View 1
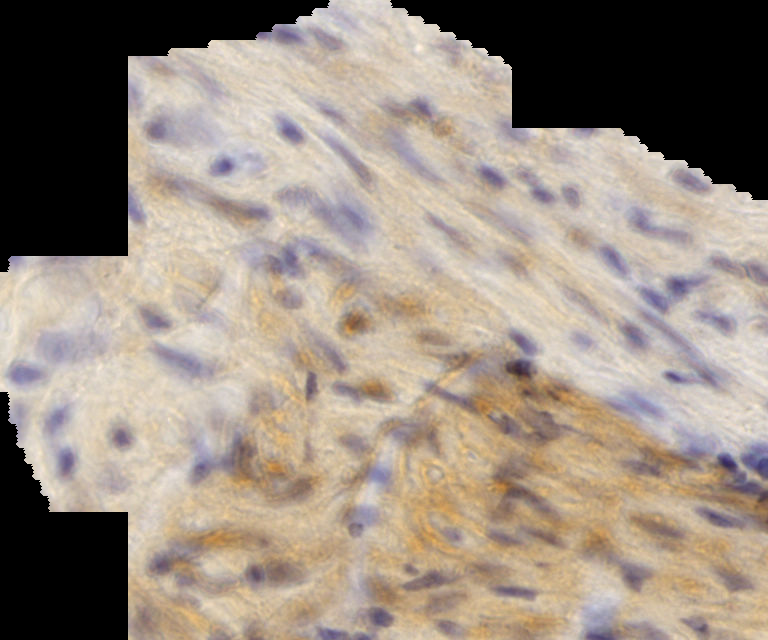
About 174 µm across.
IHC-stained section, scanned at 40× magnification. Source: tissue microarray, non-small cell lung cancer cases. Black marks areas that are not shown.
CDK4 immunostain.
The region was marked as stroma.
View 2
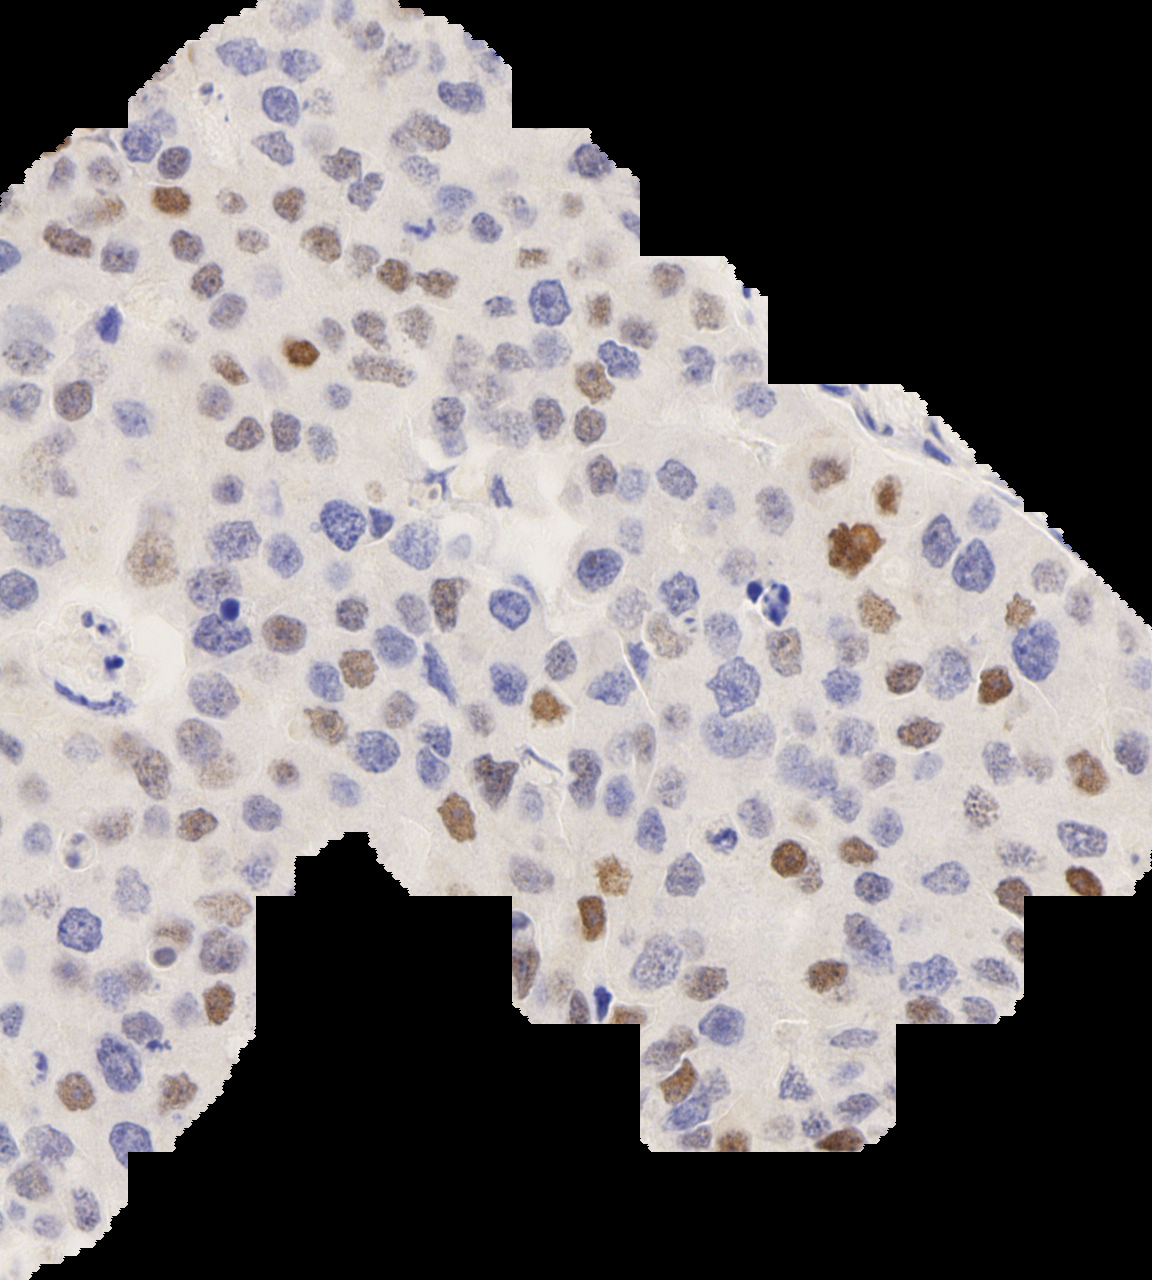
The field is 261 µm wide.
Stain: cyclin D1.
Tissue type: tumor.